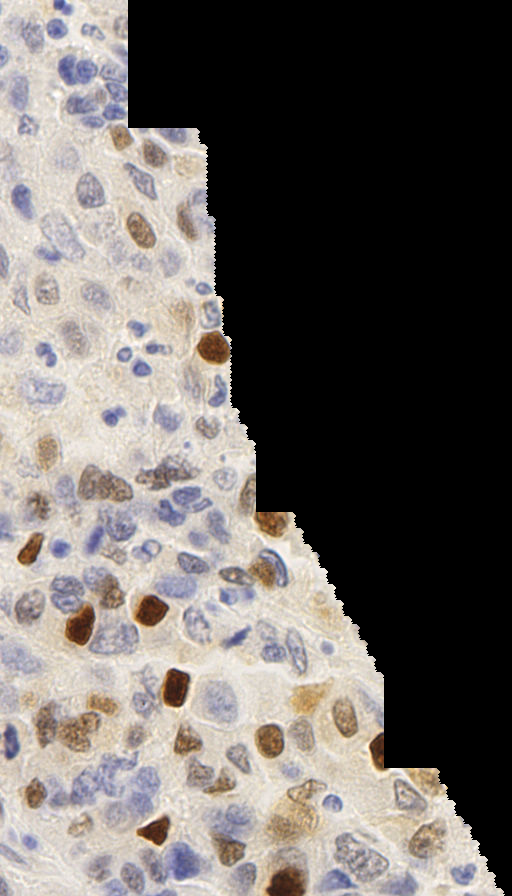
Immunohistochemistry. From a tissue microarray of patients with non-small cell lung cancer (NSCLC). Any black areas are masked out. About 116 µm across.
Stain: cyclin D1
Tissue: tumor